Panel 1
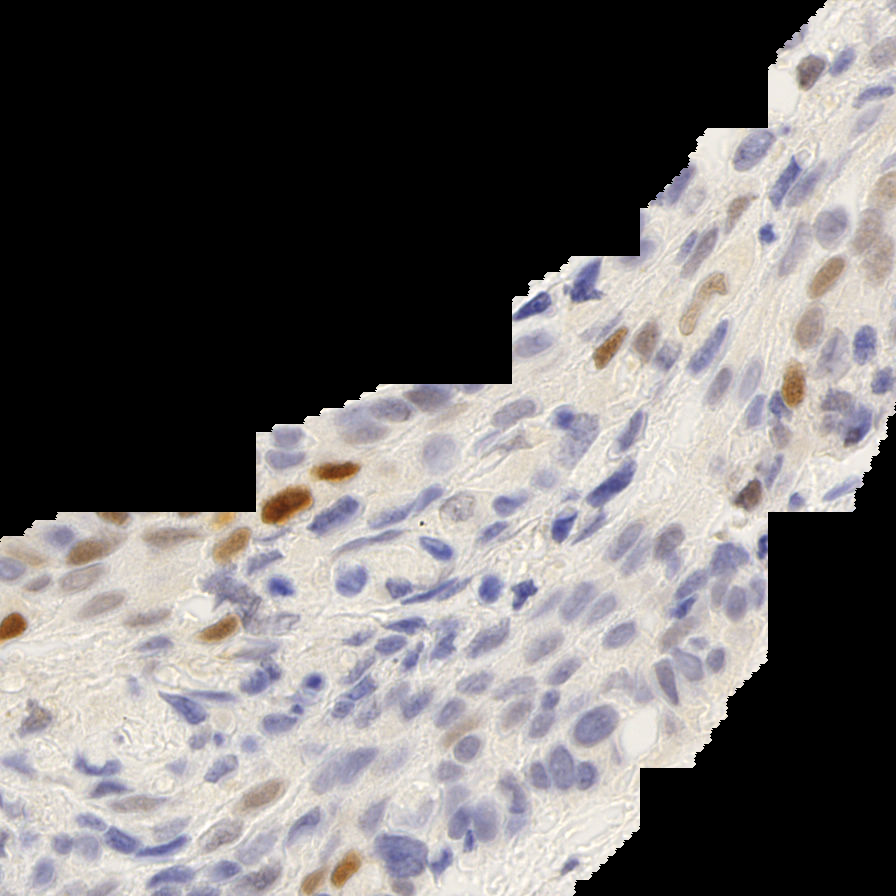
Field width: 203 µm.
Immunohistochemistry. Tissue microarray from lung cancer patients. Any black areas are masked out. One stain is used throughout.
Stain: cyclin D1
Tissue: tumor
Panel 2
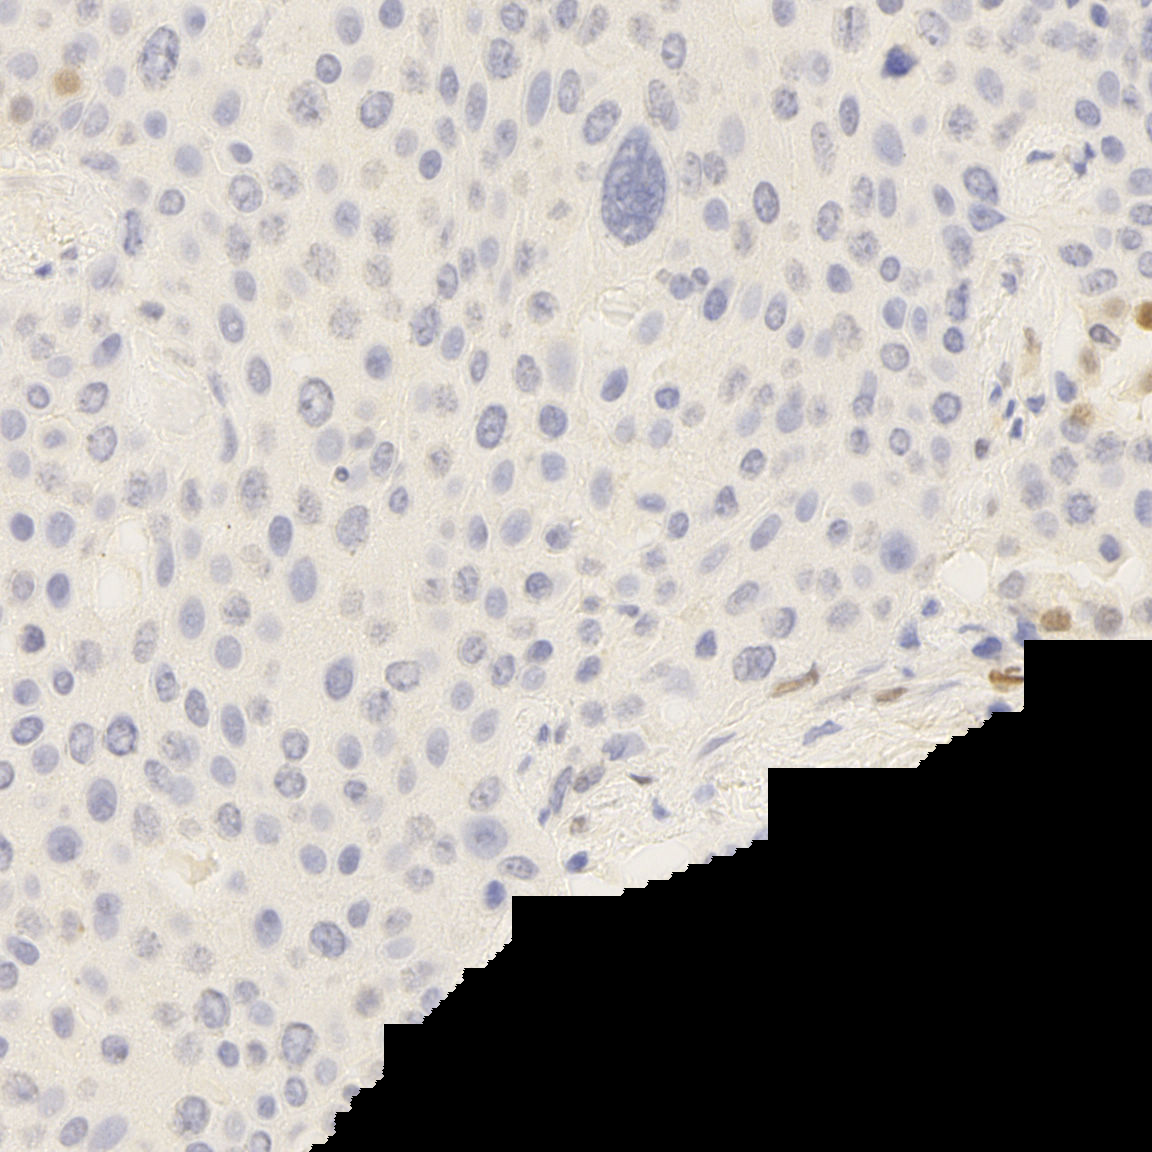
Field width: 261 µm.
Tissue: tumor
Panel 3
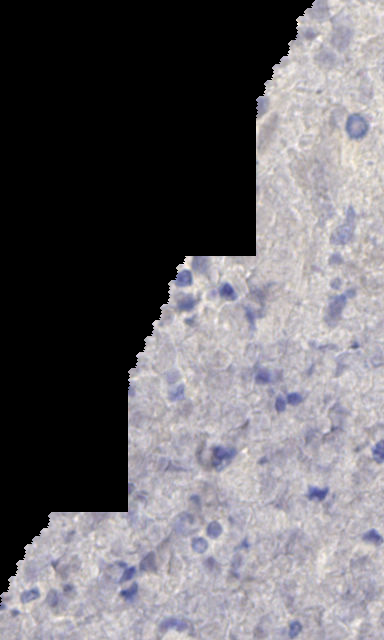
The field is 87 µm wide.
Tissue: necrosis
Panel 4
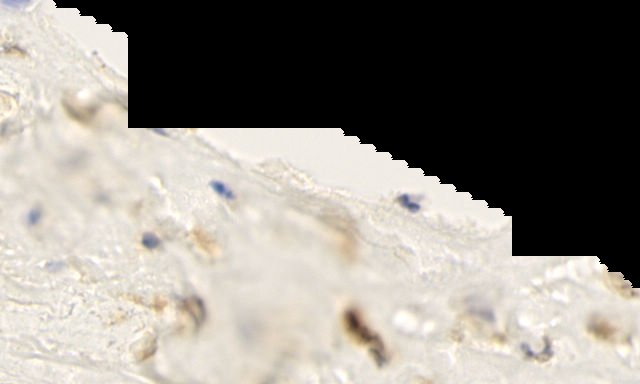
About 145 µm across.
Tissue: stroma